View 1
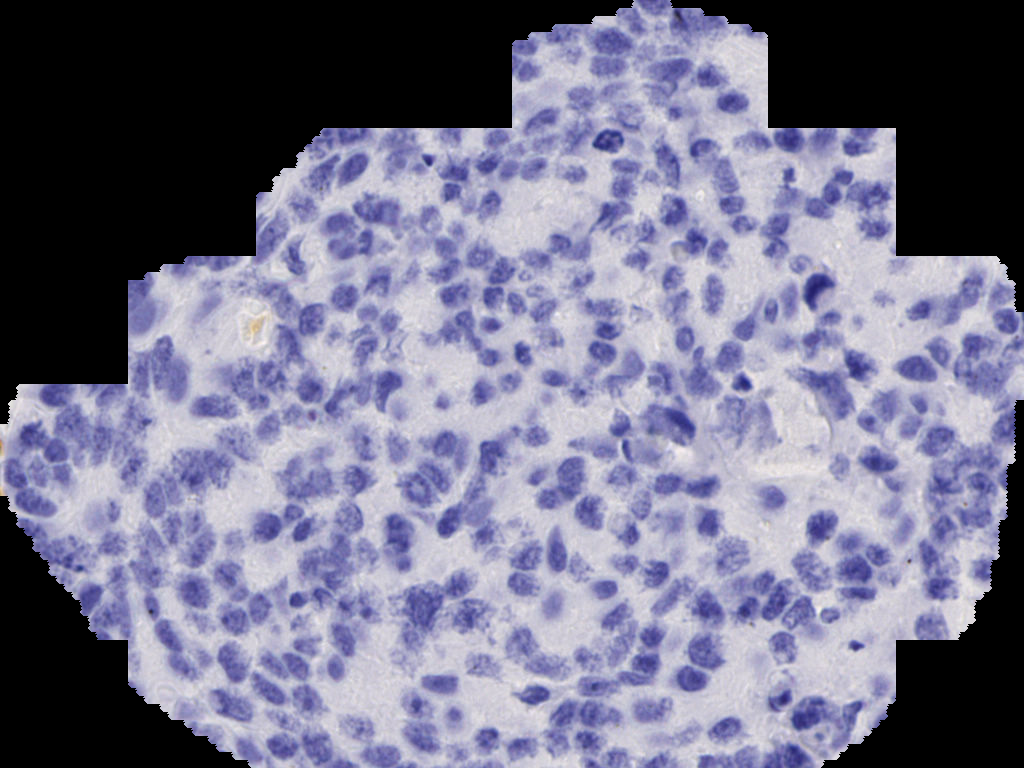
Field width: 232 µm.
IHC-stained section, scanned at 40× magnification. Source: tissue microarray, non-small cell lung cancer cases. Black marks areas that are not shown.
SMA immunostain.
This field shows tumor cells.
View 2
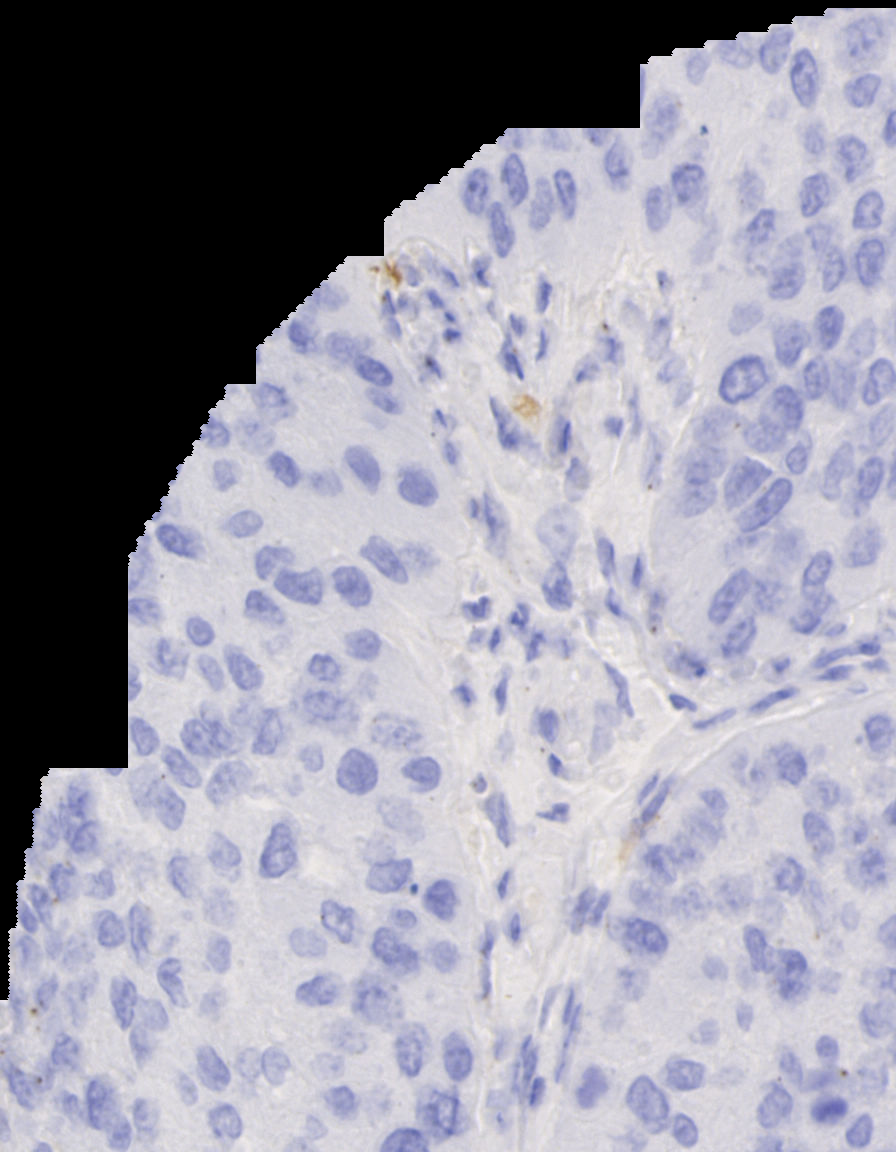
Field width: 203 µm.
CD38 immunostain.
This field shows tumor cells.
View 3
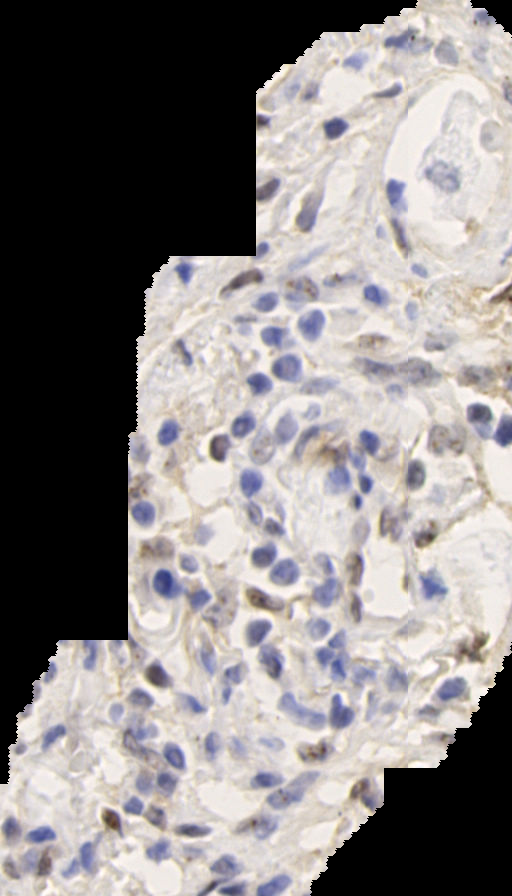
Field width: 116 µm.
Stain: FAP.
Tissue type: stroma.
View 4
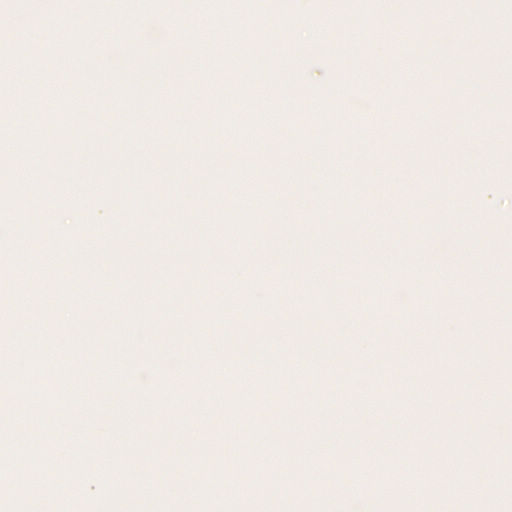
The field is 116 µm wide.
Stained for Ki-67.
Background.